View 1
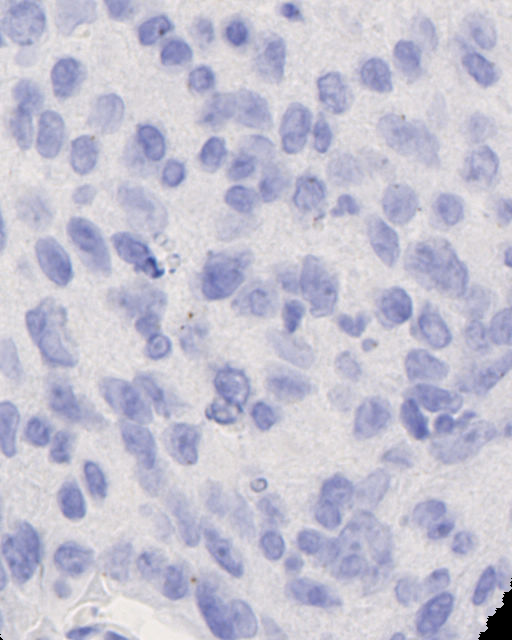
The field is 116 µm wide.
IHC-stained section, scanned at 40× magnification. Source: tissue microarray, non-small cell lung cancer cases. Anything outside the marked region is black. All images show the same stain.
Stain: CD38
Tissue: tumor
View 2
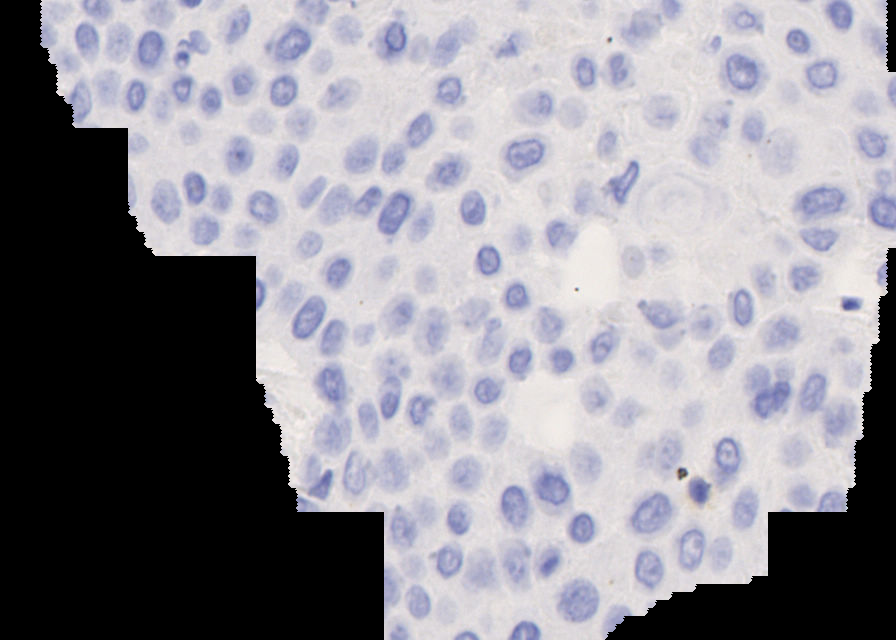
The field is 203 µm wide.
Tissue: tumor
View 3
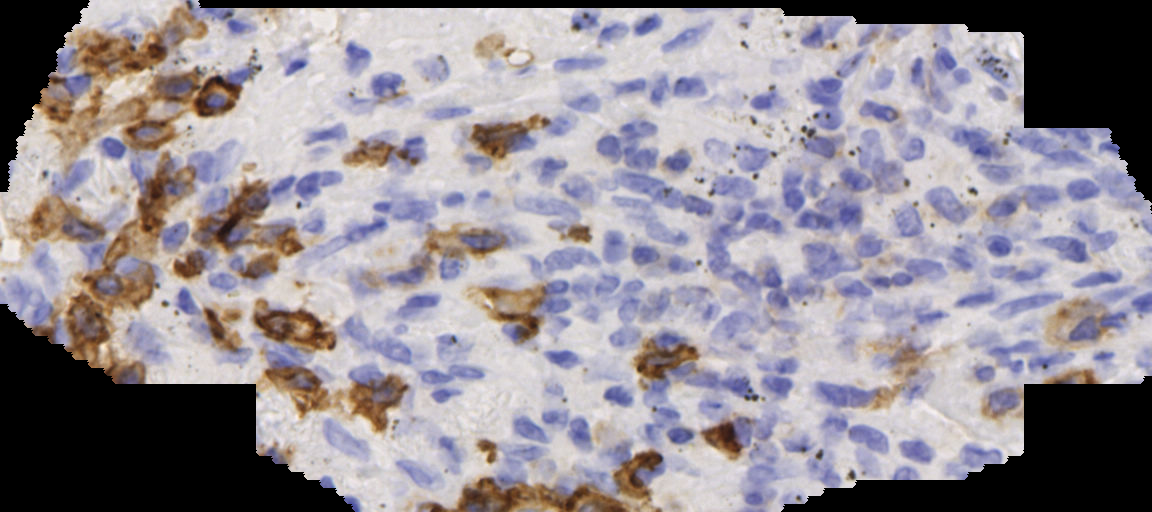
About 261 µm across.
Tissue: immune cells